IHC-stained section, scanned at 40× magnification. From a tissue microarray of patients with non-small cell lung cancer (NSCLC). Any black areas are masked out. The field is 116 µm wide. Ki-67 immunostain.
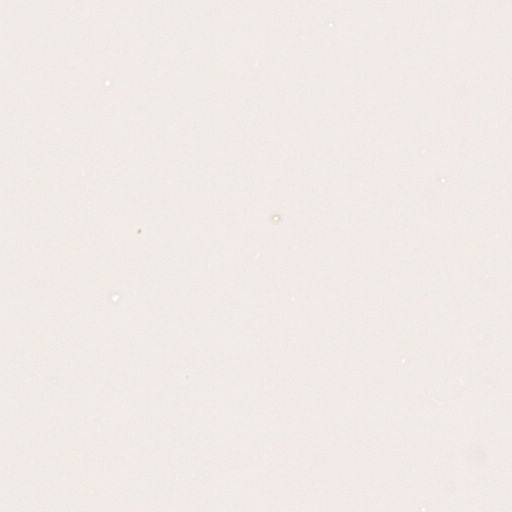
Background.